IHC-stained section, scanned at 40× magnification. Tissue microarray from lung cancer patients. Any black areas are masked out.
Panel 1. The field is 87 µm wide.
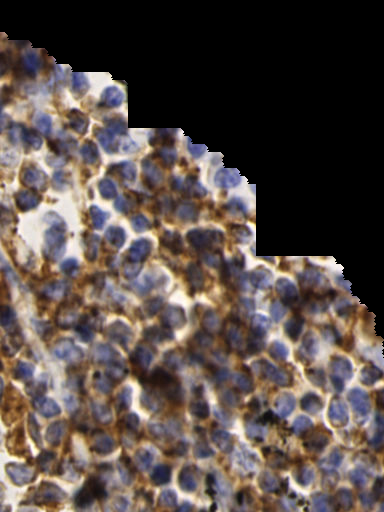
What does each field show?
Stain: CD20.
Immune cells.
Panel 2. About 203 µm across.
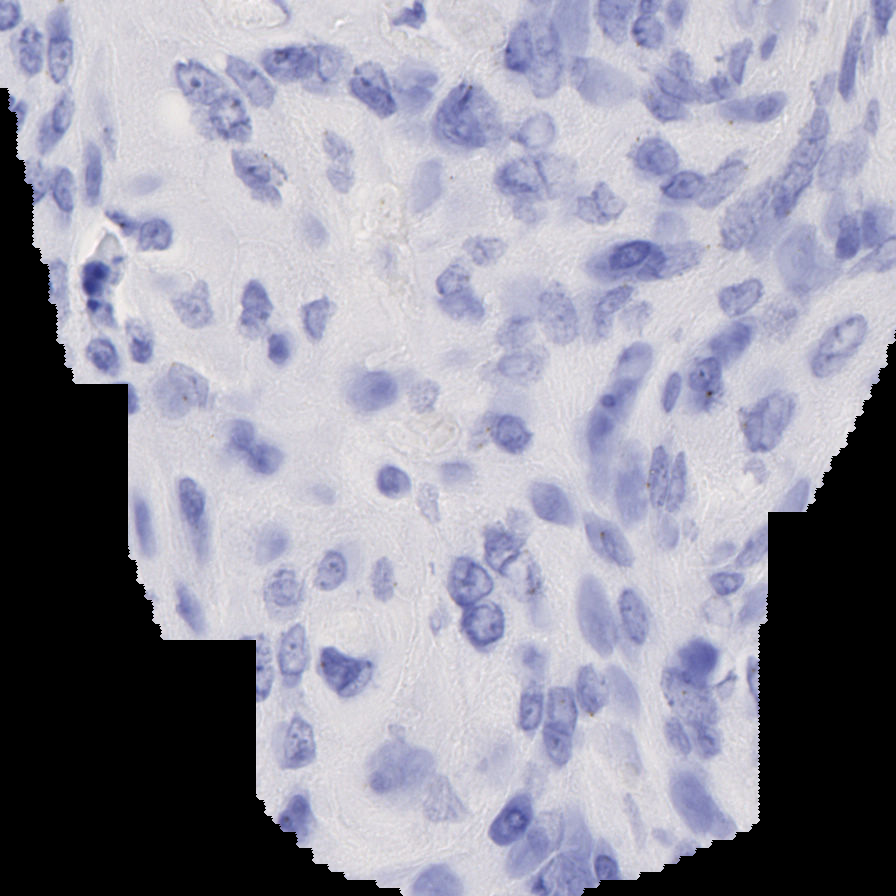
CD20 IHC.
Tumor tissue.
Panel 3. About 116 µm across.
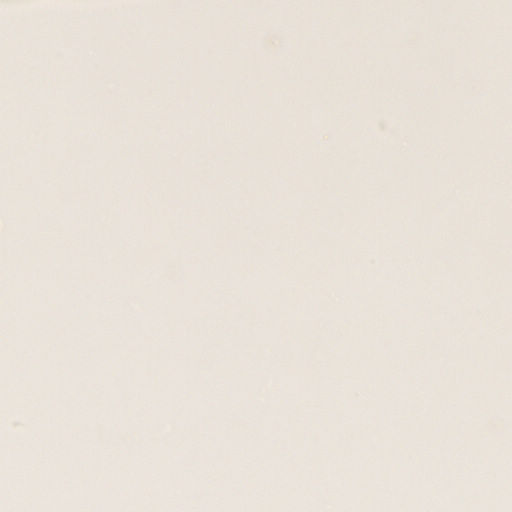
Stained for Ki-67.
Background.
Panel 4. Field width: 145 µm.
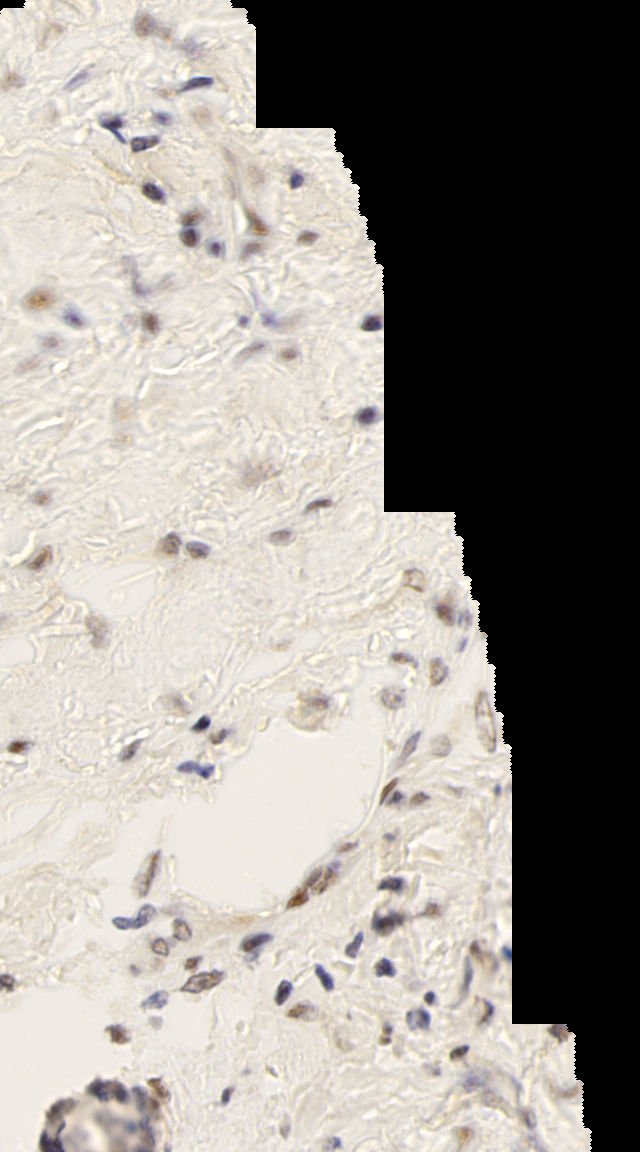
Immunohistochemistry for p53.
Stromal tissue.